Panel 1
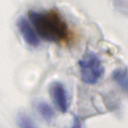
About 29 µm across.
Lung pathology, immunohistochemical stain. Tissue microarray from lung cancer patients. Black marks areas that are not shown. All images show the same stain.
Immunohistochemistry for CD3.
Tissue type: alveoli.
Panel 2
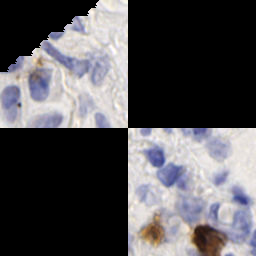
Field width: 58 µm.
The region was marked as alveoli.